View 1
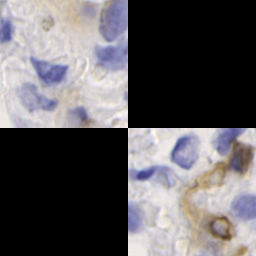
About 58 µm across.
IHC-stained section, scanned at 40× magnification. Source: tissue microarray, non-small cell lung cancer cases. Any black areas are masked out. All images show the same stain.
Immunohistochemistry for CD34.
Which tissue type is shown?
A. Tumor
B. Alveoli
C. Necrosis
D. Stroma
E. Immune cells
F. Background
B. Alveoli
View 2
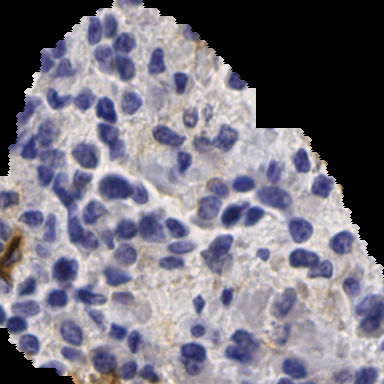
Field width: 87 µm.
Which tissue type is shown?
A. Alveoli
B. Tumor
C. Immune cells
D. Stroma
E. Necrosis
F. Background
C. Immune cells